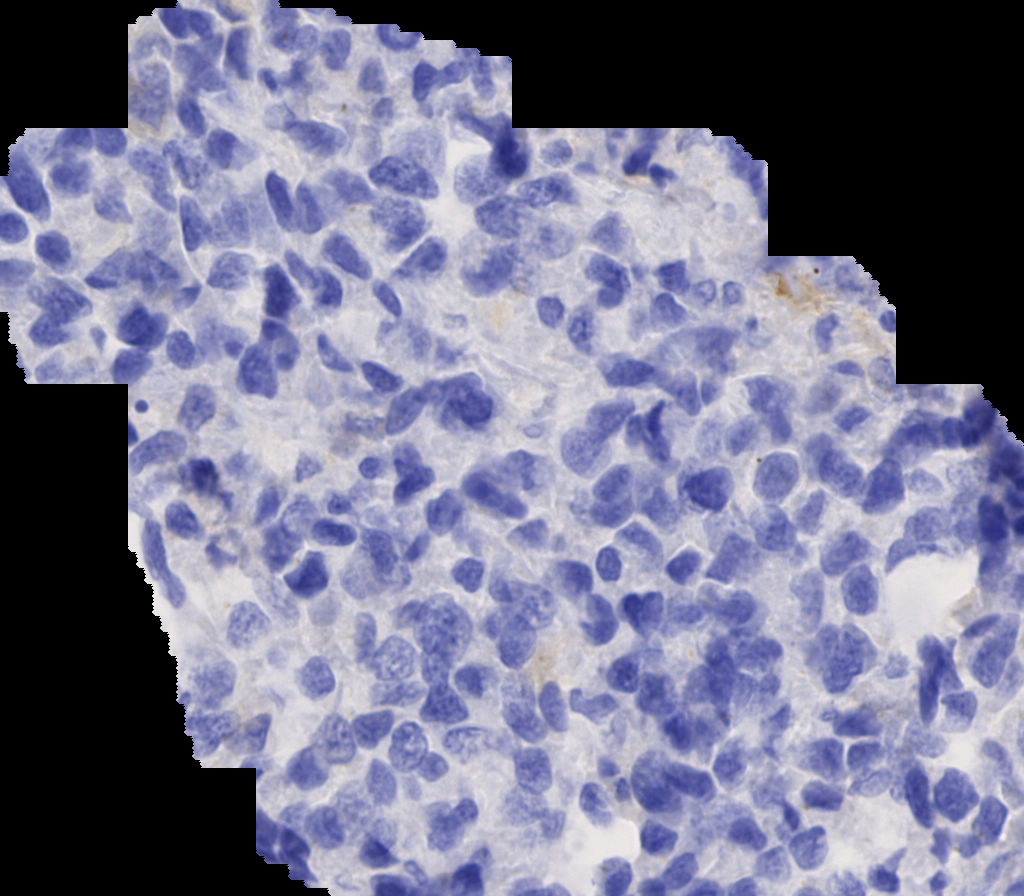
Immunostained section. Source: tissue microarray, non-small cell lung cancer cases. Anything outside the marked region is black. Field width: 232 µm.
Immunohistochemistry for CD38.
The field consists mainly of tumor.